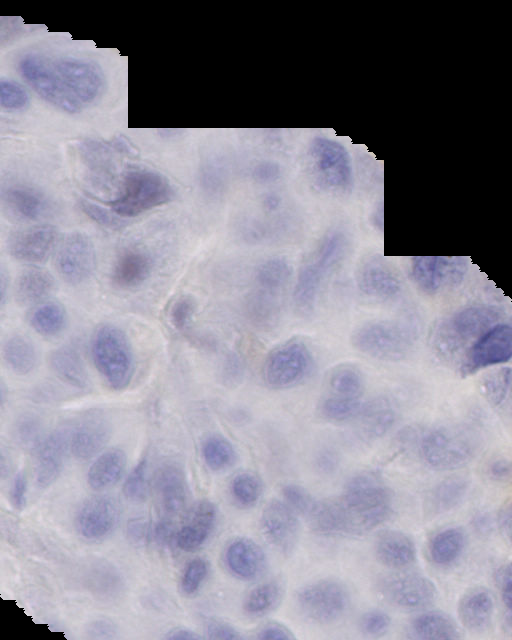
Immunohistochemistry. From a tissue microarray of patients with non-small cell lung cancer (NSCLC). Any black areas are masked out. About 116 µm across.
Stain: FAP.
Tissue type: tumor.